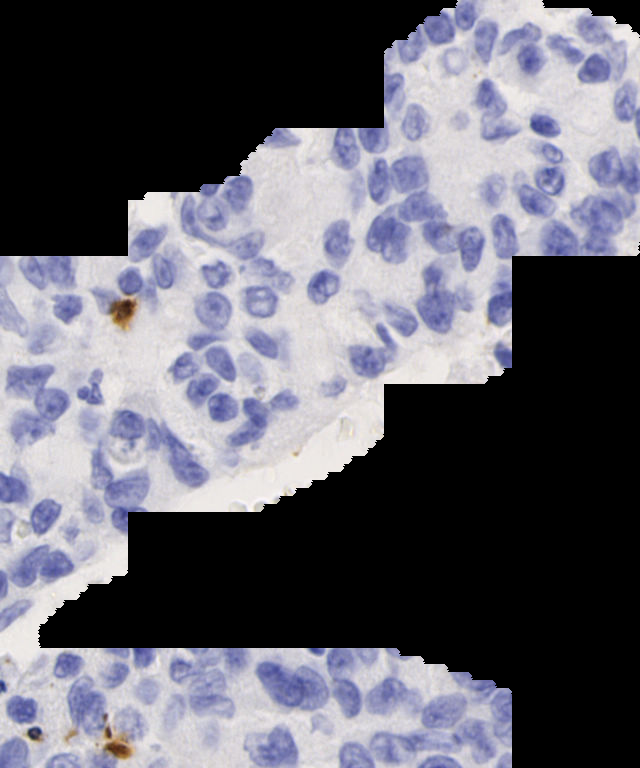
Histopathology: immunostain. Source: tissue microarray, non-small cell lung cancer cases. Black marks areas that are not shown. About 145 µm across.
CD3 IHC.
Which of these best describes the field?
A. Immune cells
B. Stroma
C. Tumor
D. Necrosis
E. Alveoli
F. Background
C. Tumor